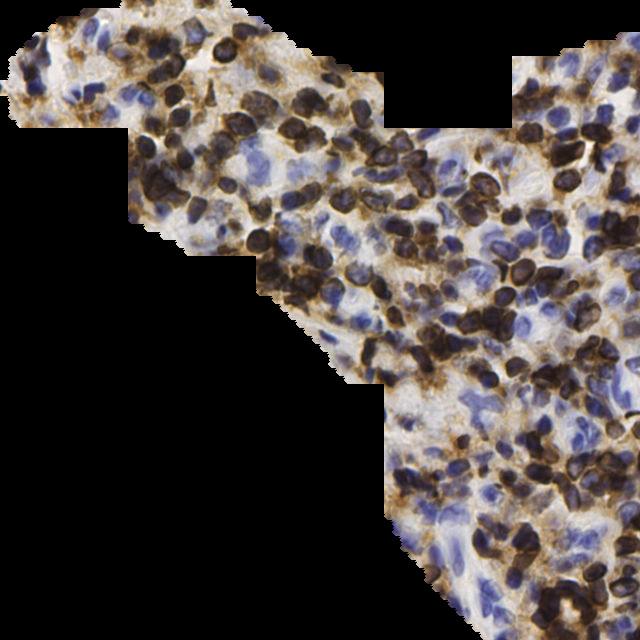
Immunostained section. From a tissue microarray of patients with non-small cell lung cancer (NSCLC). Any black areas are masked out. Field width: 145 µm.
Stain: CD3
Tissue: immune cells